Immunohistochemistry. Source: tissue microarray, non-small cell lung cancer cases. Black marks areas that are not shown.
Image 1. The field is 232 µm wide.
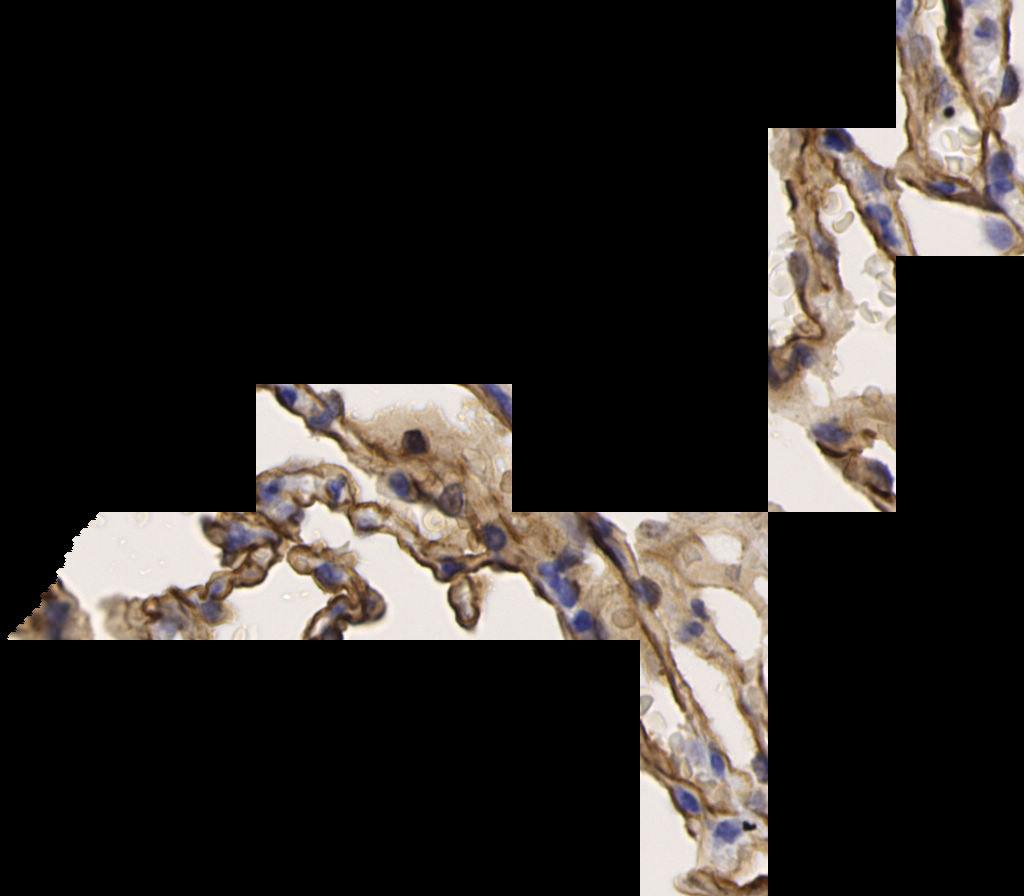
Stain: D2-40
Tissue: alveoli
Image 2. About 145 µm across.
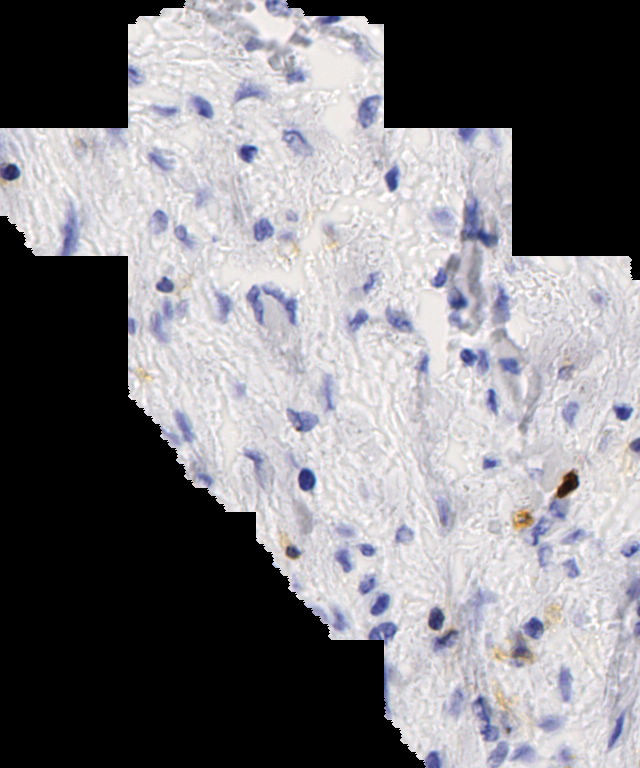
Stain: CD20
Tissue: stroma
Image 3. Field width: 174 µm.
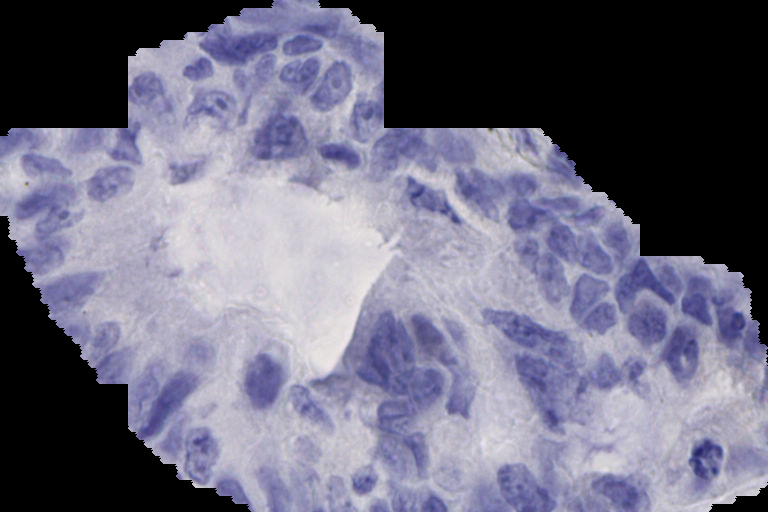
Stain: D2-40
Tissue: tumor